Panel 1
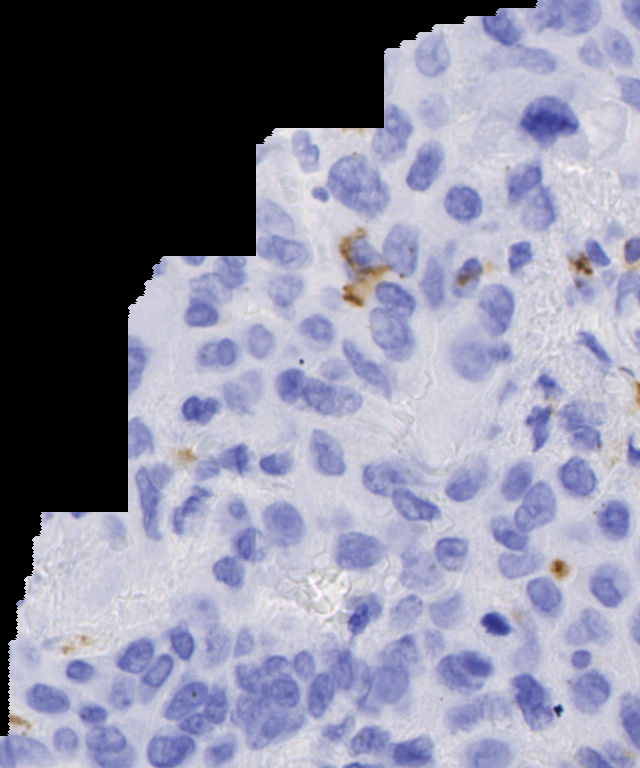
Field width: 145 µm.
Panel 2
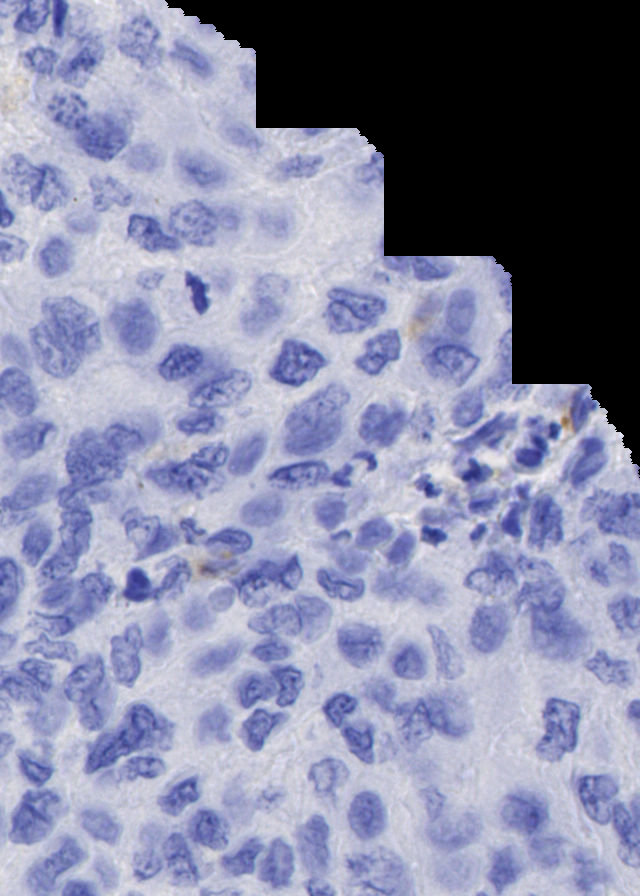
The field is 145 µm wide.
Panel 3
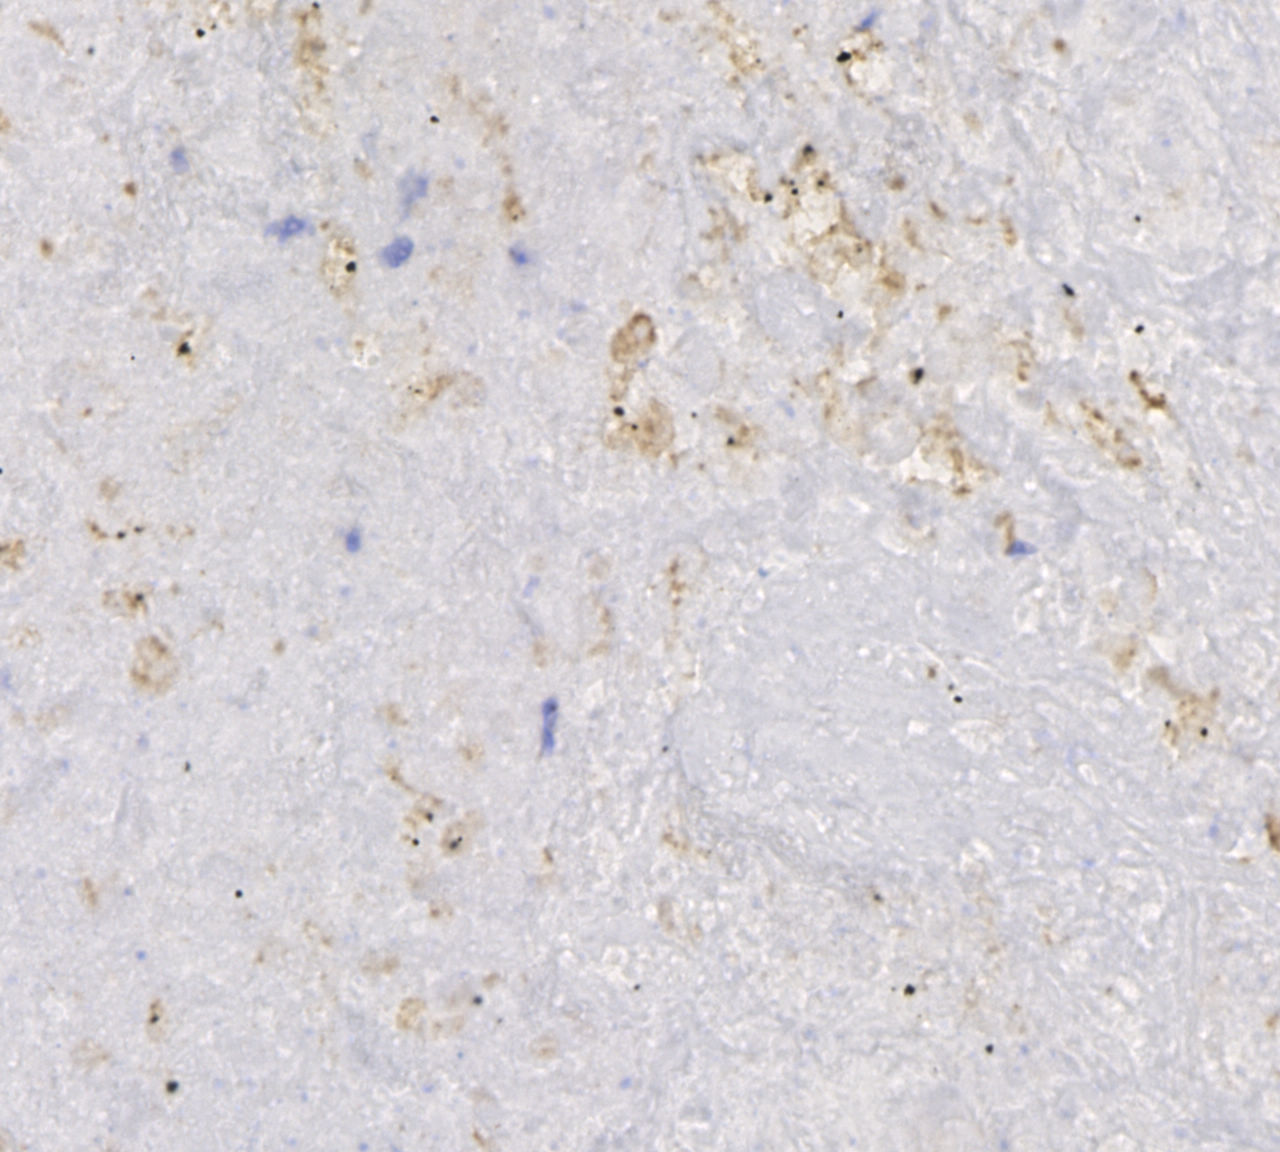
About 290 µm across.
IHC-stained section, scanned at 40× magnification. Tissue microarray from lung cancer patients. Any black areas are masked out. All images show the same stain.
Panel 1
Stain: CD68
Tissue: tumor
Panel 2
Tissue: tumor
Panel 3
Tissue: necrosis